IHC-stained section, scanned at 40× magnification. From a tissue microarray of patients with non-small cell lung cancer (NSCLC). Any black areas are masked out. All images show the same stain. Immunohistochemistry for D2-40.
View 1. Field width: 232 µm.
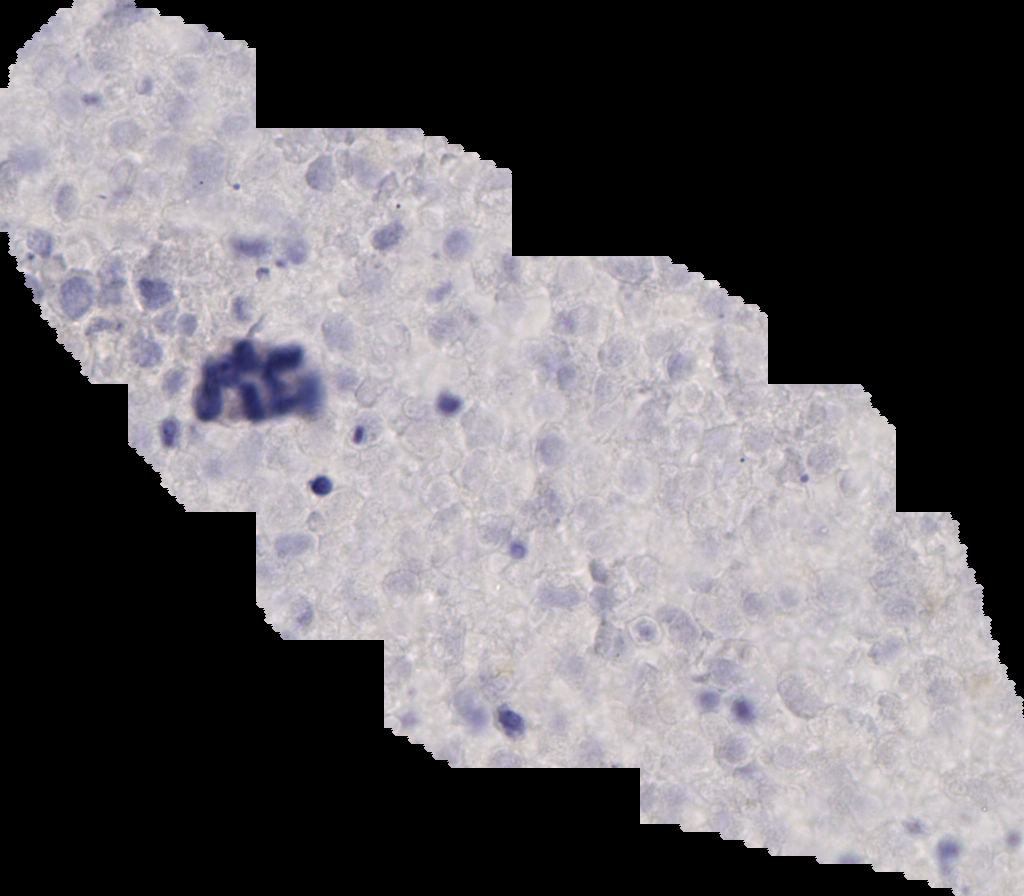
Necrosis.
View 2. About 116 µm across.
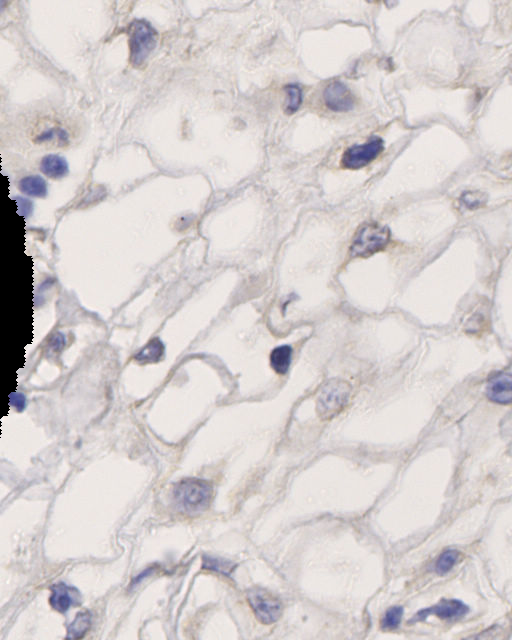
Predominantly tumor.